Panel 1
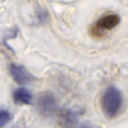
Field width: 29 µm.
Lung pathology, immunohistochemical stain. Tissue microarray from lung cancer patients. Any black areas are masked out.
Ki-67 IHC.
The field consists mainly of alveolar tissue.
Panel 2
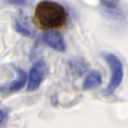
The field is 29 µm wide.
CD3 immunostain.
Predominantly alveolar tissue.
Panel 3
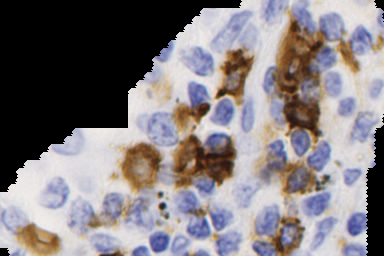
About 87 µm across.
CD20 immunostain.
Predominantly immune cells.